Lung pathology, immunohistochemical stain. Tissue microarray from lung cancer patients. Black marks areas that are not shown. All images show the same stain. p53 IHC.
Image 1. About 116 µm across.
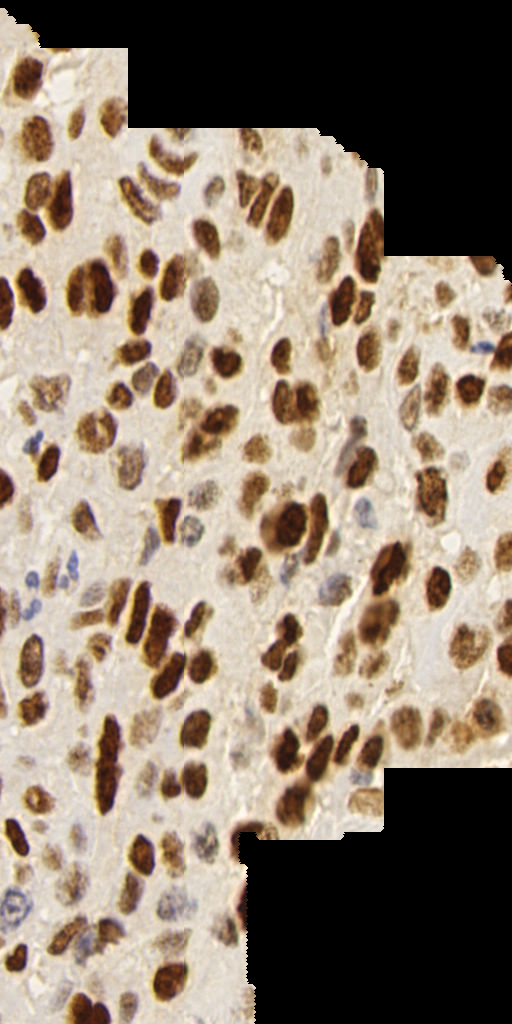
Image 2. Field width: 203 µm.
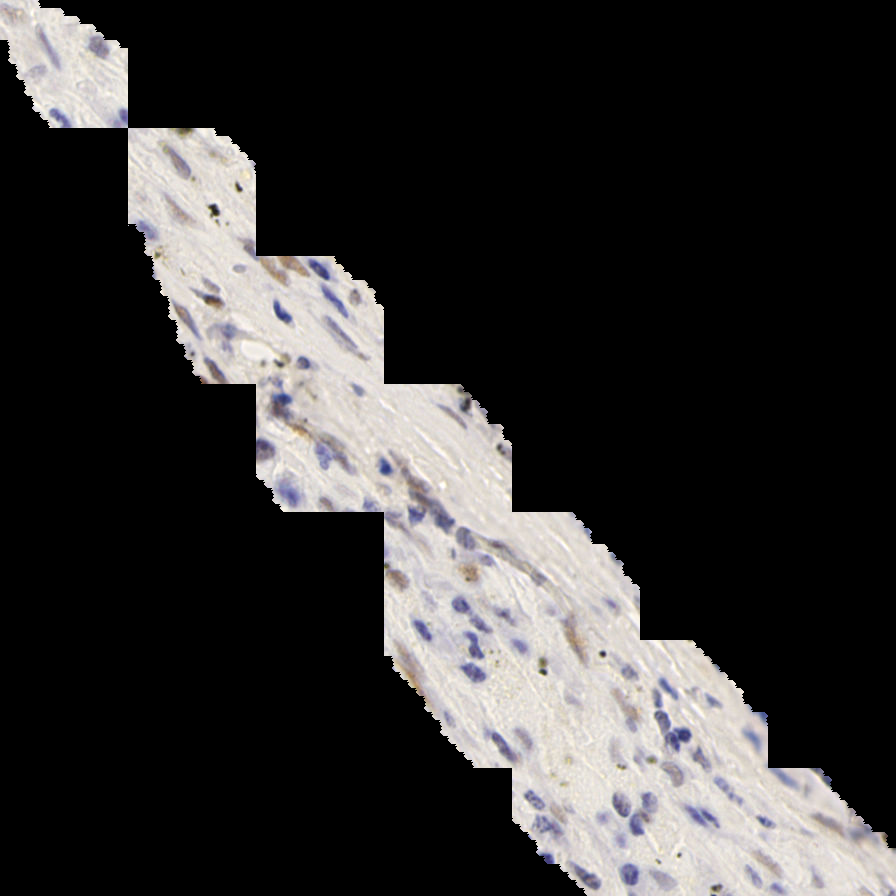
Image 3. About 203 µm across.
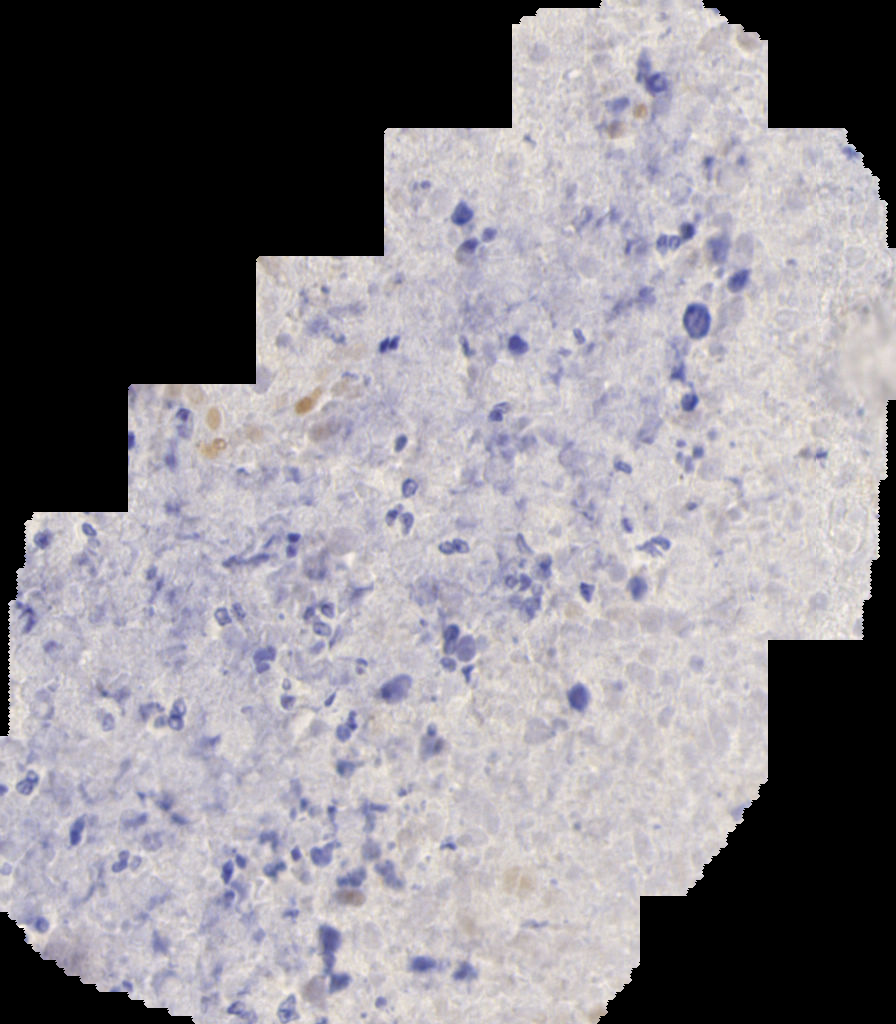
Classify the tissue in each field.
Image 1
Tumor.
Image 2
Stromal tissue.
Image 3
Necrosis.